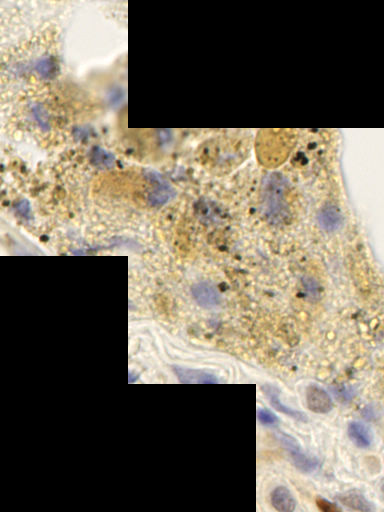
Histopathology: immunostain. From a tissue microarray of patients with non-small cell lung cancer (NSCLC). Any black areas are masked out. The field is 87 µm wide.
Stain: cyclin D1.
This field shows alveolar tissue.